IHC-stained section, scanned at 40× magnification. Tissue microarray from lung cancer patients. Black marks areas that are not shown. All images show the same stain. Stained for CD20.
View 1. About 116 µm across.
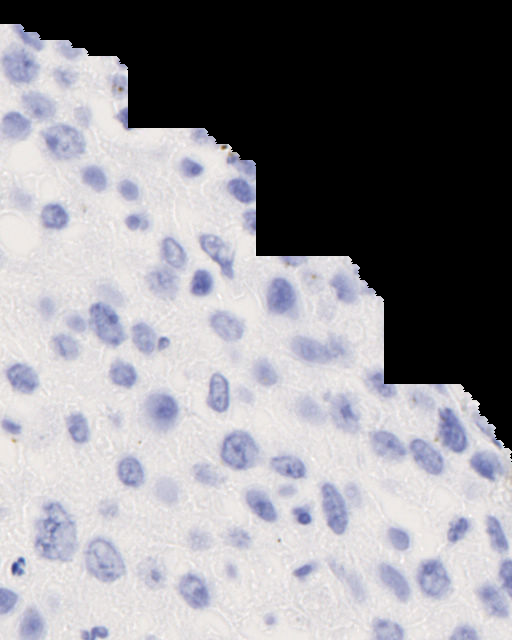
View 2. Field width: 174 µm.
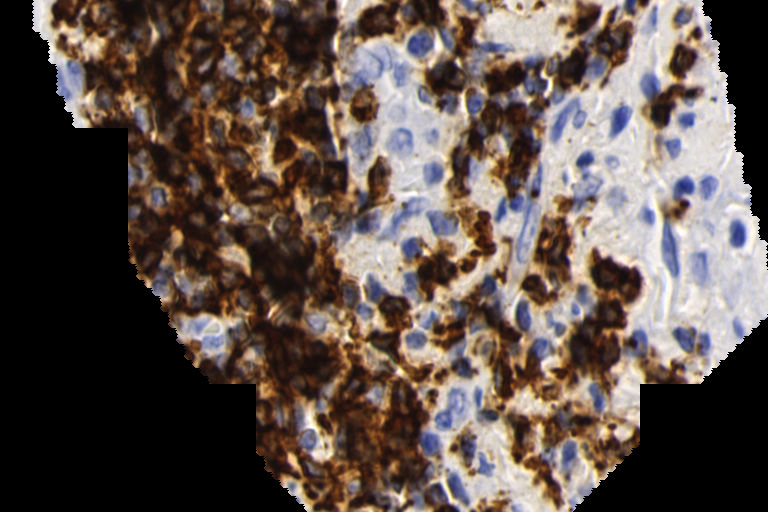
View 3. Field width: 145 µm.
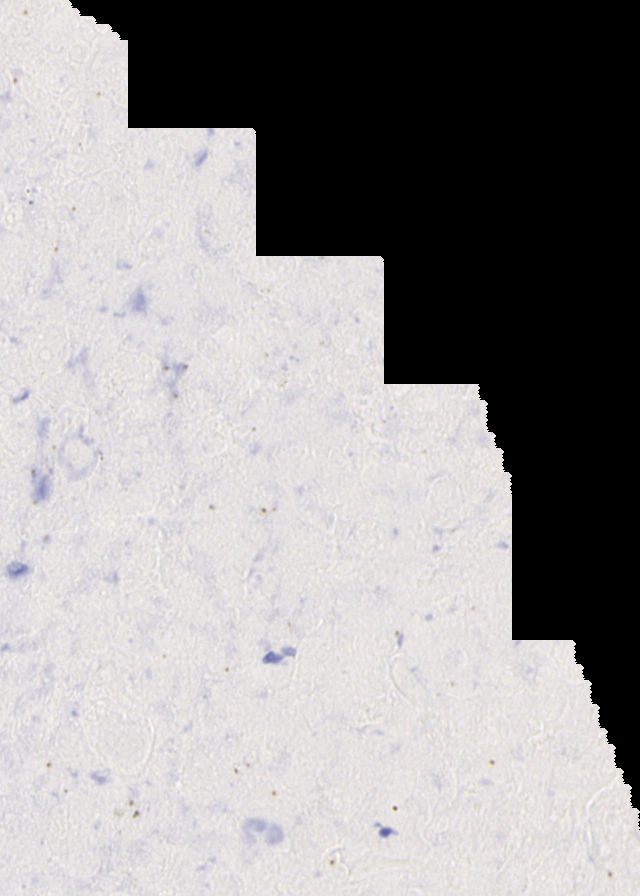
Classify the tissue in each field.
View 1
Tumor tissue.
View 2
Immune cells.
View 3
Necrosis.